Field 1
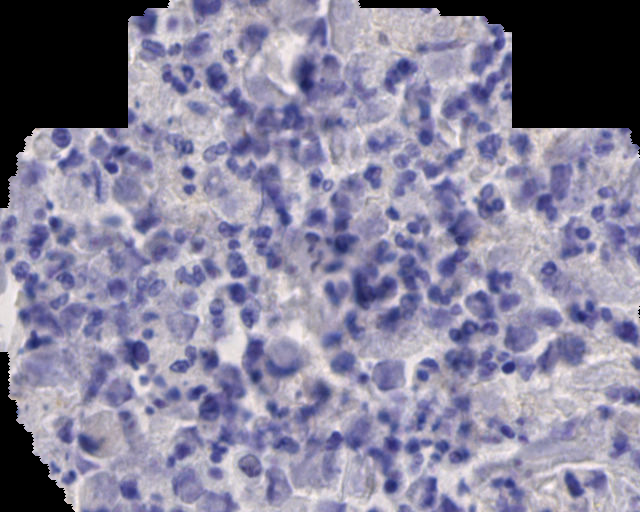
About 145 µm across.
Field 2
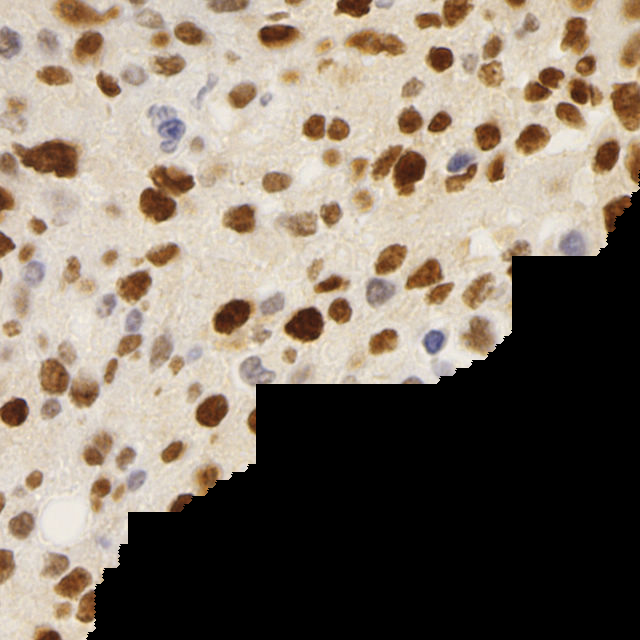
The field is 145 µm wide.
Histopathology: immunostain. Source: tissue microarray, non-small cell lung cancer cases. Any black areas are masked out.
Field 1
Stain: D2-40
Tissue: necrosis
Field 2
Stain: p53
Tissue: tumor